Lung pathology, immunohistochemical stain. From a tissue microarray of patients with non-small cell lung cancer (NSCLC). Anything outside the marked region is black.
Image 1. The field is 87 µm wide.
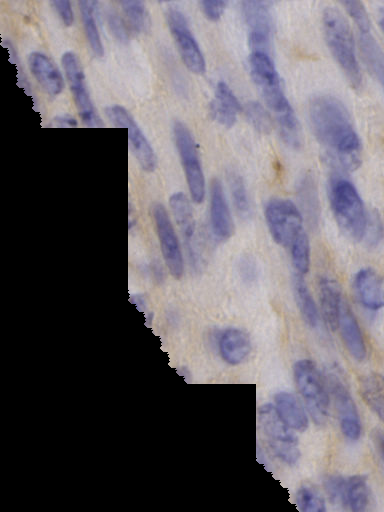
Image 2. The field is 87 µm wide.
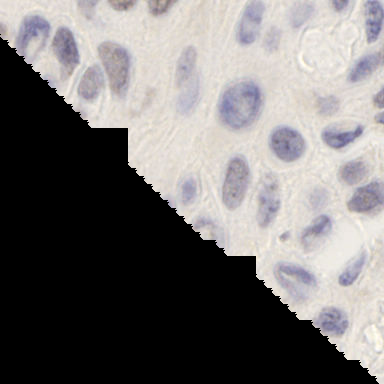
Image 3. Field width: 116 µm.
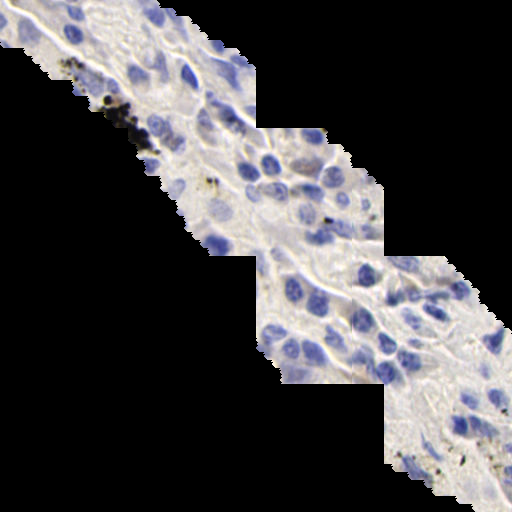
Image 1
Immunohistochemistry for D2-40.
Tissue type: tumor tissue.
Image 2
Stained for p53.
Tumor tissue.
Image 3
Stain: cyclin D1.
Stroma.